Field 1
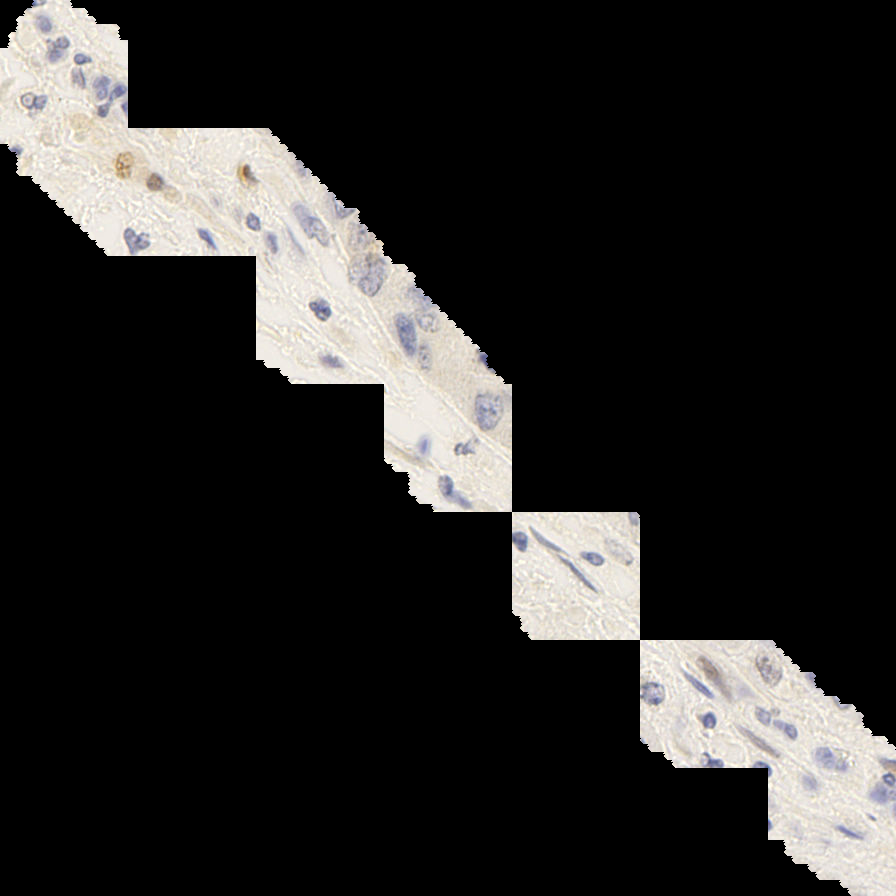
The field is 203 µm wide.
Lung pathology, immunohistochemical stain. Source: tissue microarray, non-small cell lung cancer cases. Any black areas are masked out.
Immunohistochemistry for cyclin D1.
This field shows stromal tissue.
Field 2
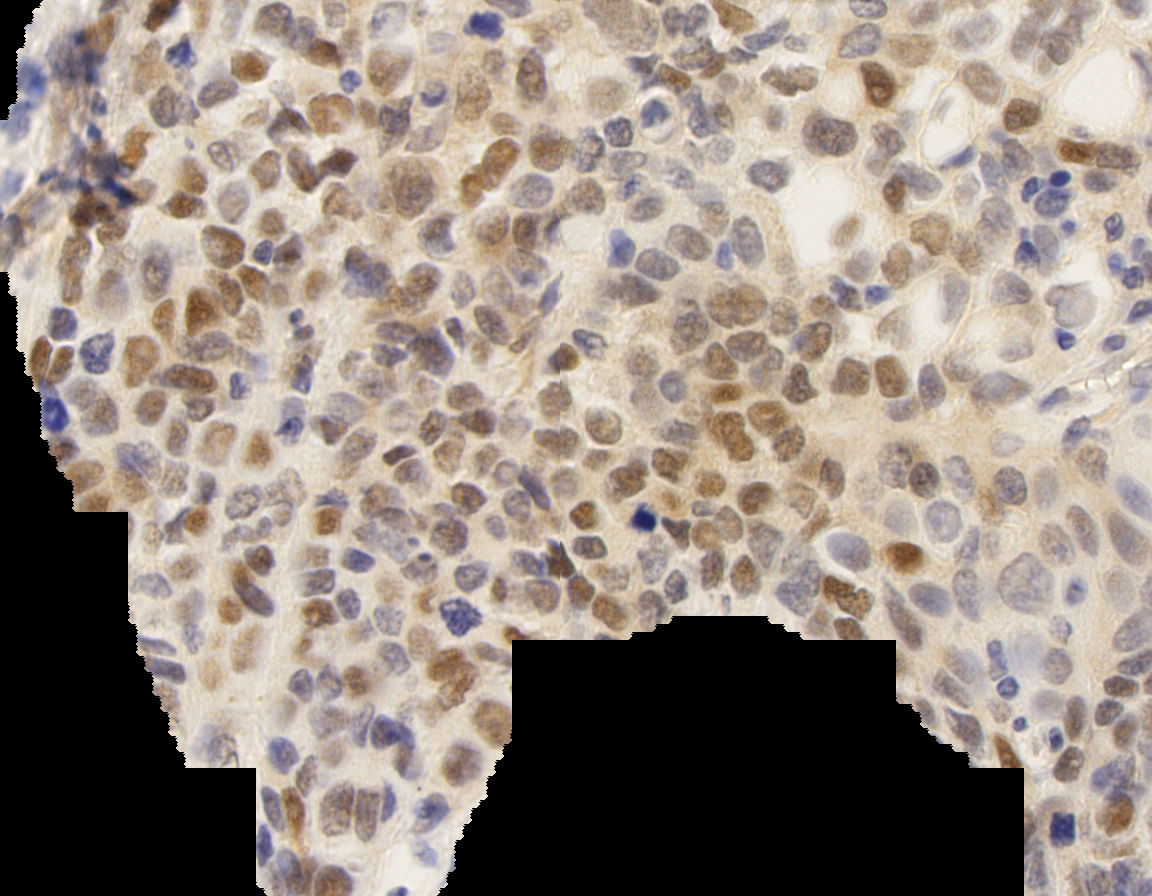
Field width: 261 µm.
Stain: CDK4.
Predominantly tumor tissue.
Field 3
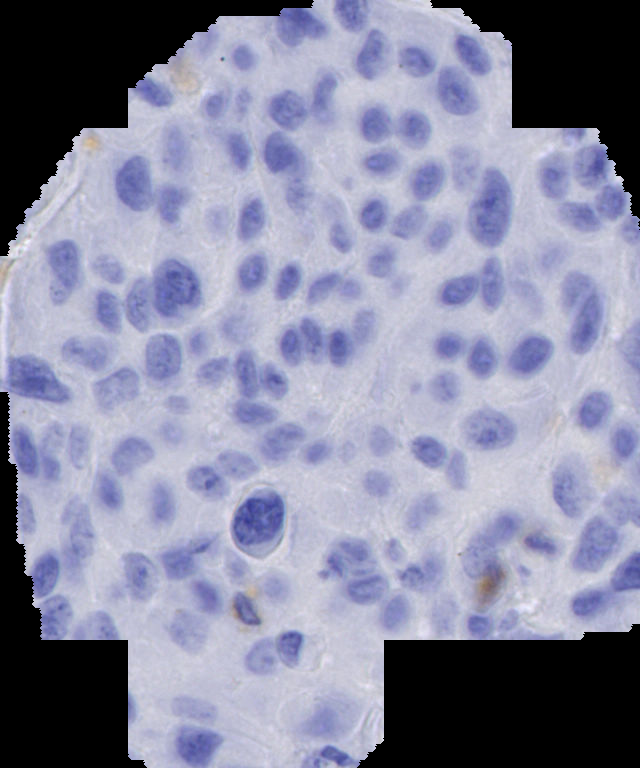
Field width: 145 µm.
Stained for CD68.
This field shows tumor tissue.
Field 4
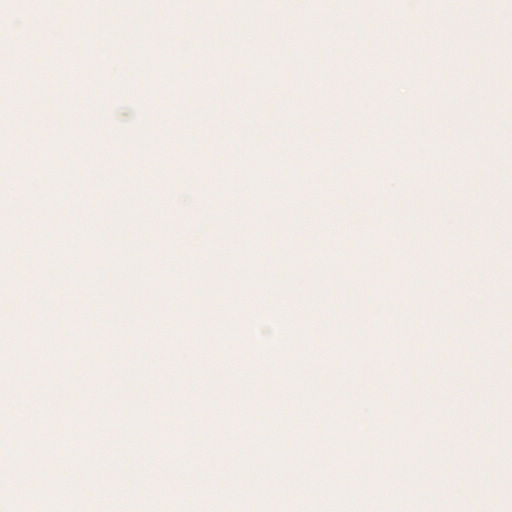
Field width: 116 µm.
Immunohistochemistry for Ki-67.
Background.